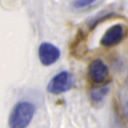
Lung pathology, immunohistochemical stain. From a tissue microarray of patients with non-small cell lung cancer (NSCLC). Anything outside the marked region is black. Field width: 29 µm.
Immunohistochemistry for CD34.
Alveolar tissue.